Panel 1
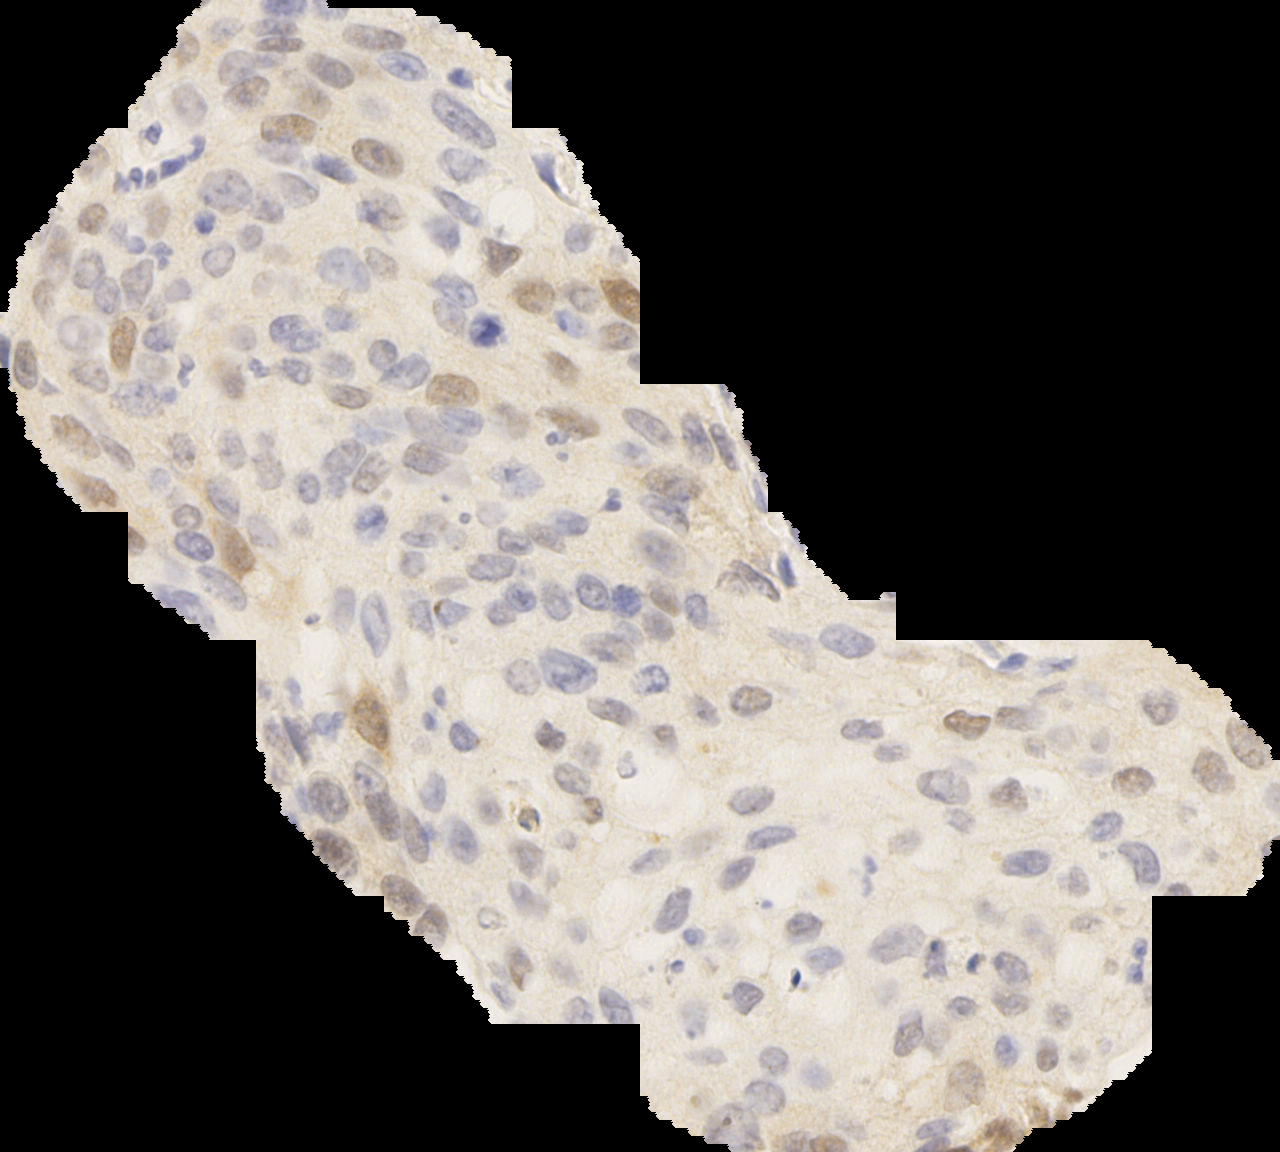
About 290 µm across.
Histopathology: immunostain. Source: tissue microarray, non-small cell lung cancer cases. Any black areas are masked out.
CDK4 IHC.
The region was marked as tumor cells.
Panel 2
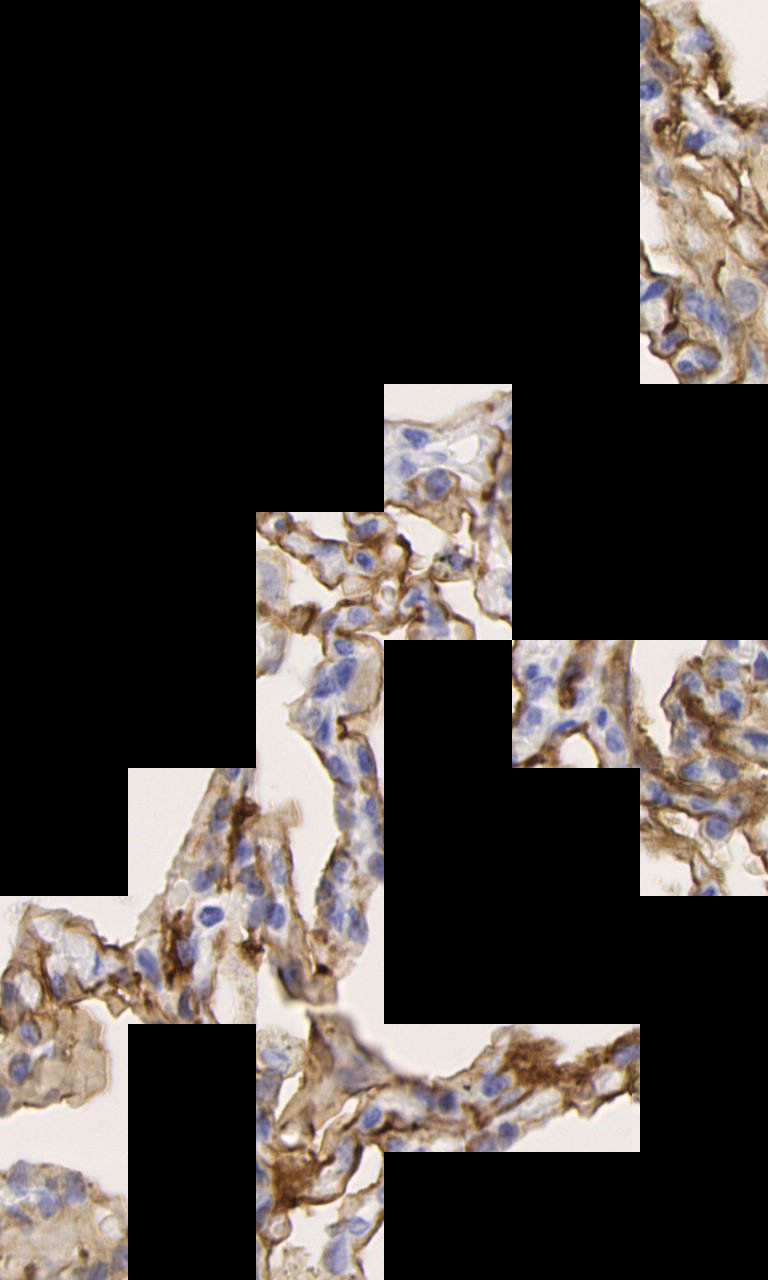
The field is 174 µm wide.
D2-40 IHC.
Predominantly alveolar tissue.